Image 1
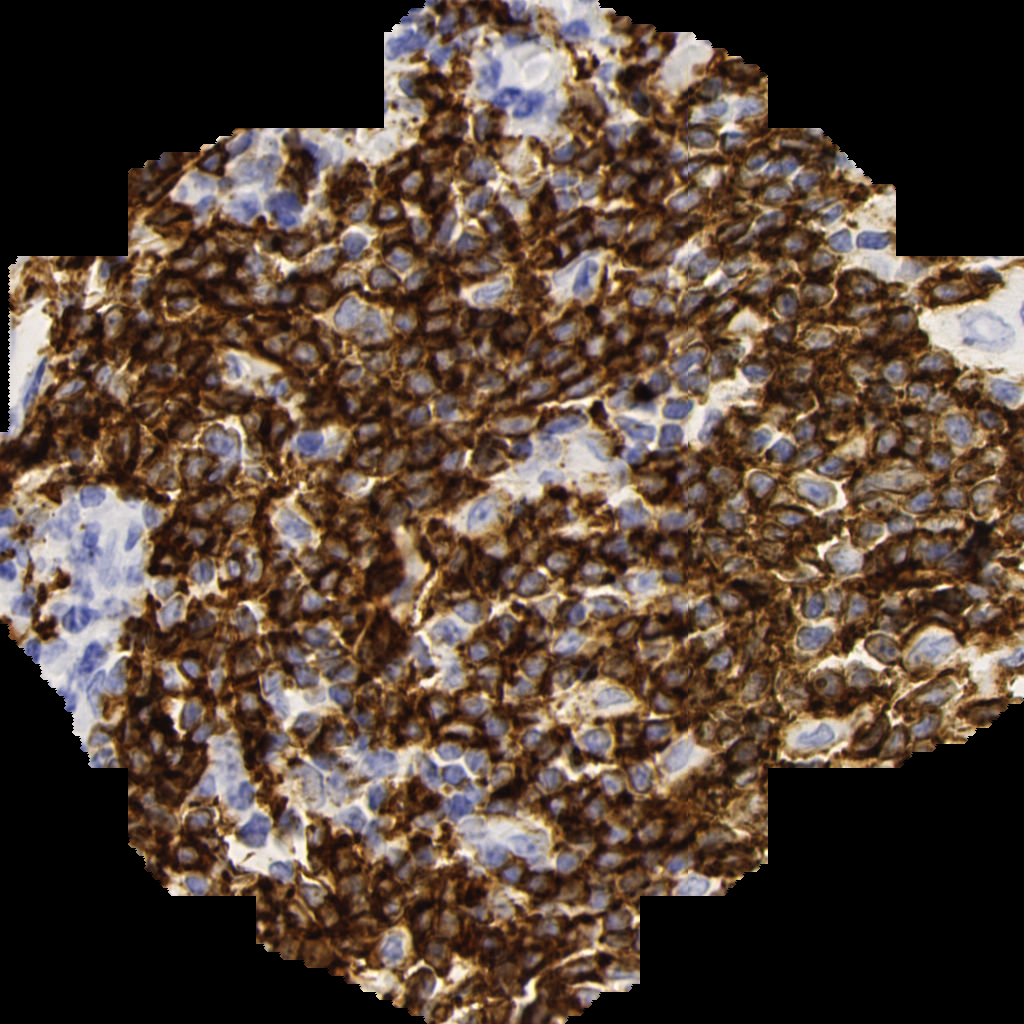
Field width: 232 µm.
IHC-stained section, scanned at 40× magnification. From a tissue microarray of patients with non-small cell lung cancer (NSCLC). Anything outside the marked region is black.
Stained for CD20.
Predominantly immune cells.
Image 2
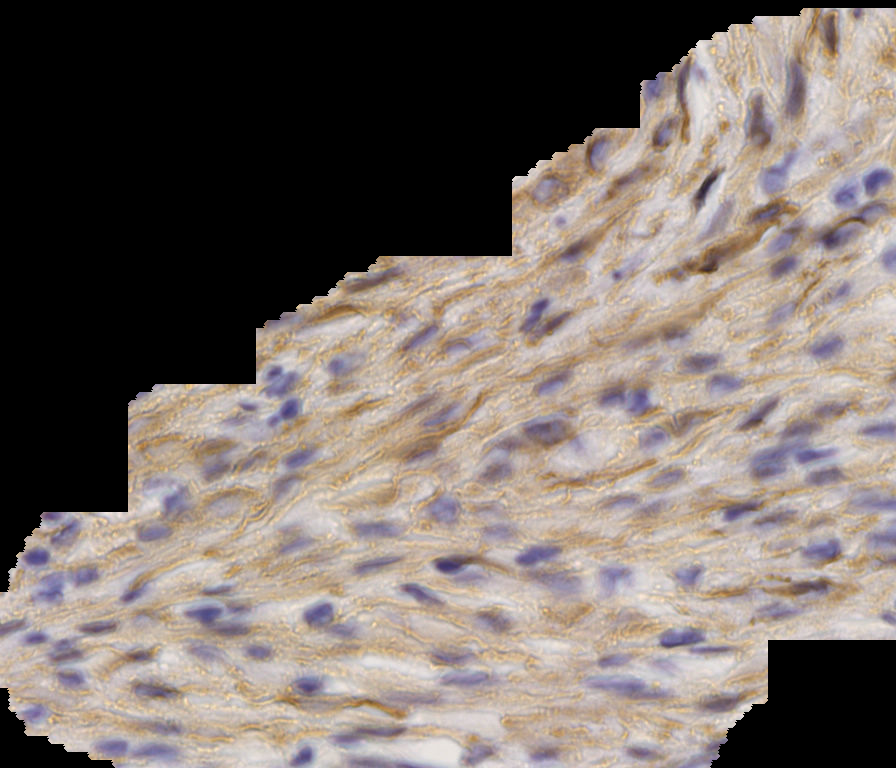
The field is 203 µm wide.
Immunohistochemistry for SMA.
The field consists mainly of stromal tissue.
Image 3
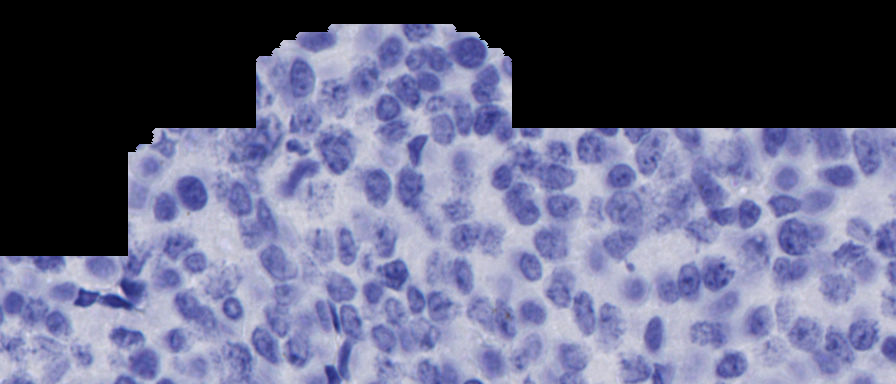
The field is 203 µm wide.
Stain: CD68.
Predominantly tumor tissue.
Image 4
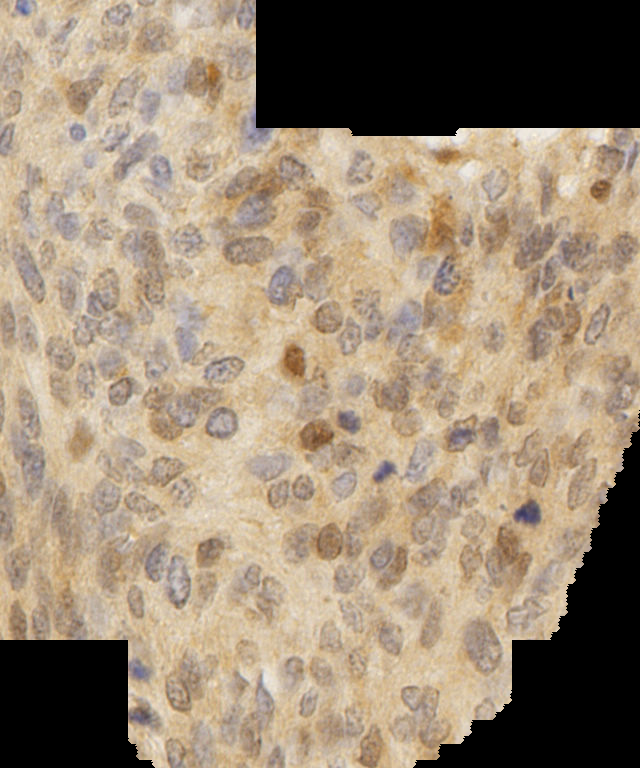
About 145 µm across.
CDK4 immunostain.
Tumor tissue.